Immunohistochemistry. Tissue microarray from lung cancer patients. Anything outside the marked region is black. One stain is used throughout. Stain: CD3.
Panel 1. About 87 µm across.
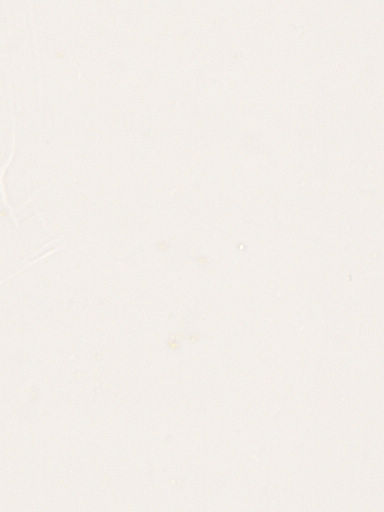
Labeled "background".
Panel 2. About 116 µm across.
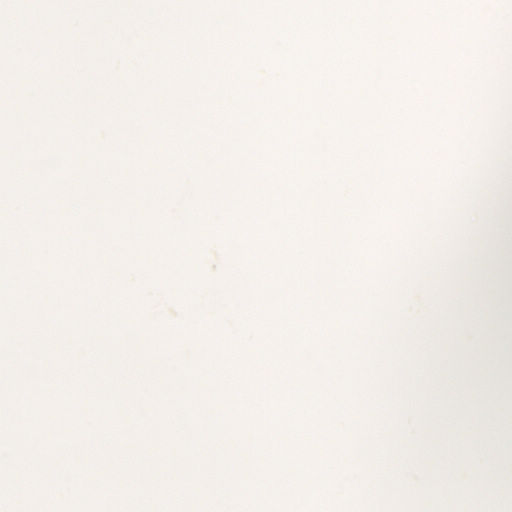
Background.
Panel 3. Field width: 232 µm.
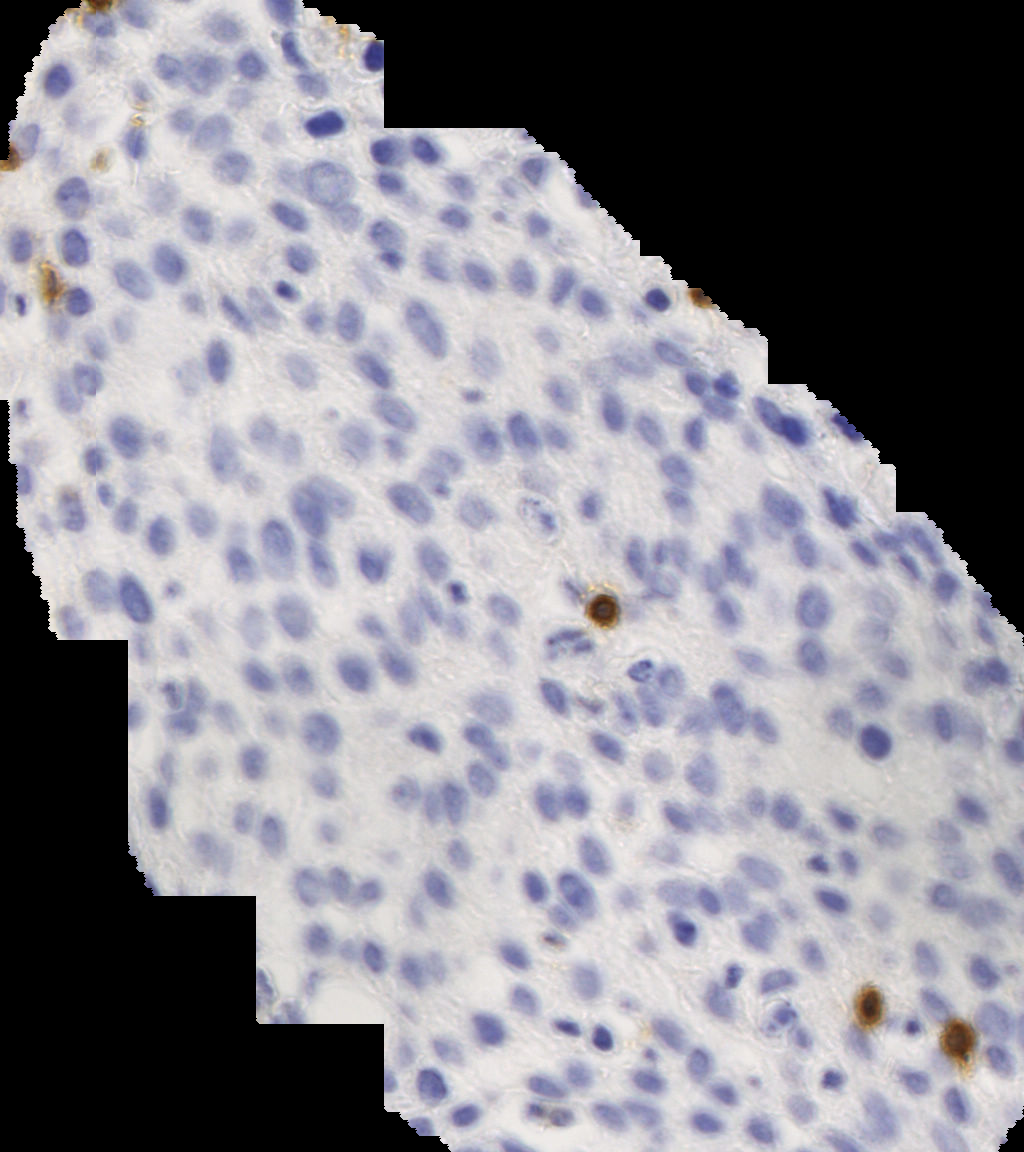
Tumor tissue.